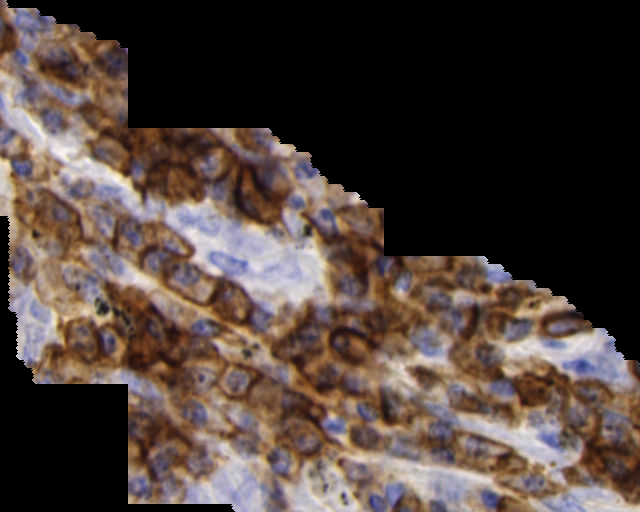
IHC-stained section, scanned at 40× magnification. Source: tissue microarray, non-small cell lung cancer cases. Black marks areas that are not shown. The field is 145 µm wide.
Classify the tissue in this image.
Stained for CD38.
Immune cells.